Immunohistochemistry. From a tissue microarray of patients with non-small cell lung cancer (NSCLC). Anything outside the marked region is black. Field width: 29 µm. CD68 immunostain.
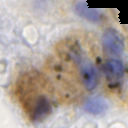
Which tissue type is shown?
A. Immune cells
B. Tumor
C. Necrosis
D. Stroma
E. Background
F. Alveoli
F. Alveoli